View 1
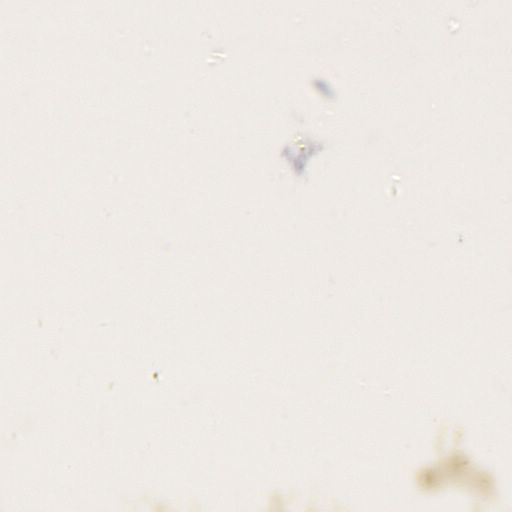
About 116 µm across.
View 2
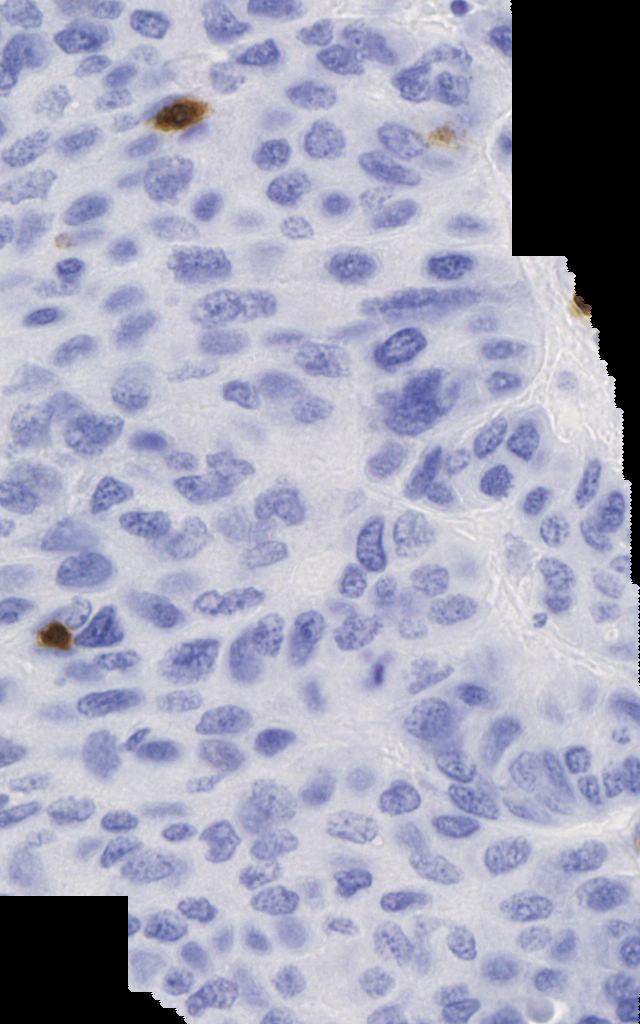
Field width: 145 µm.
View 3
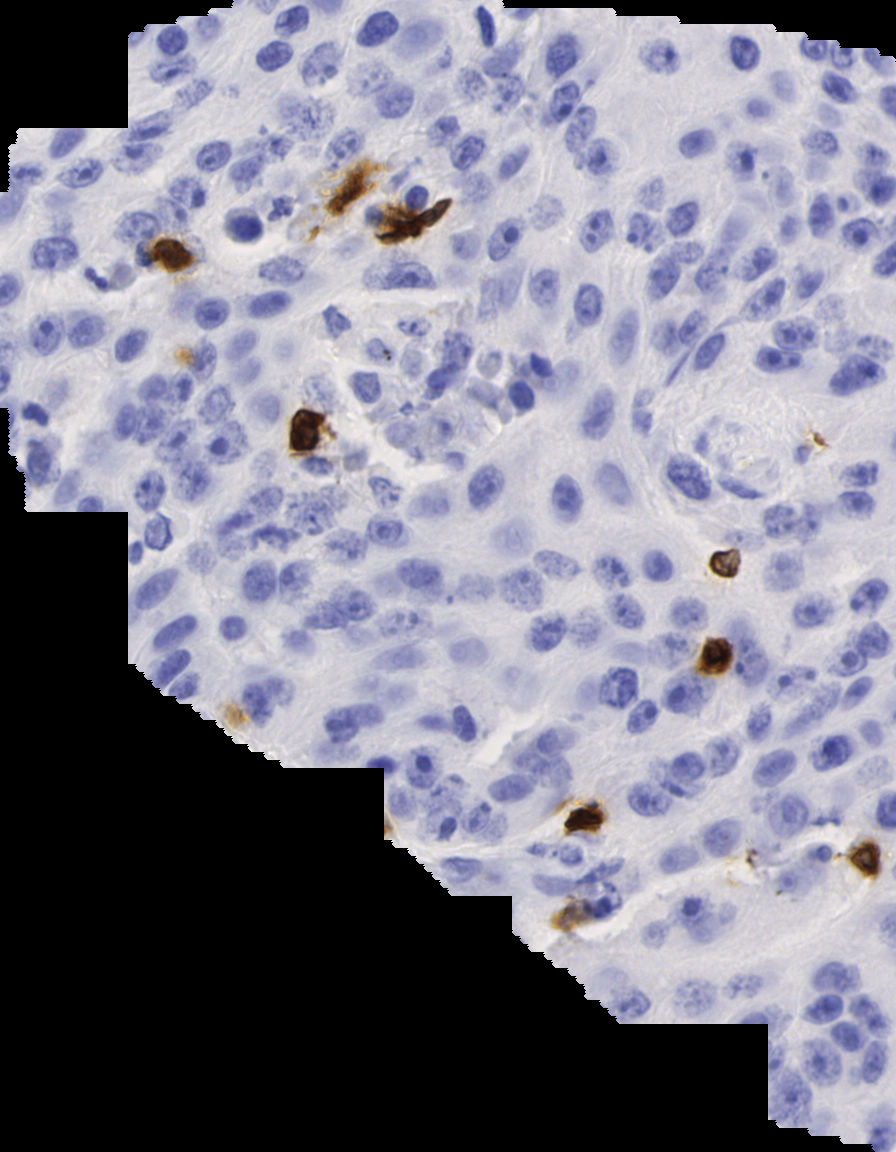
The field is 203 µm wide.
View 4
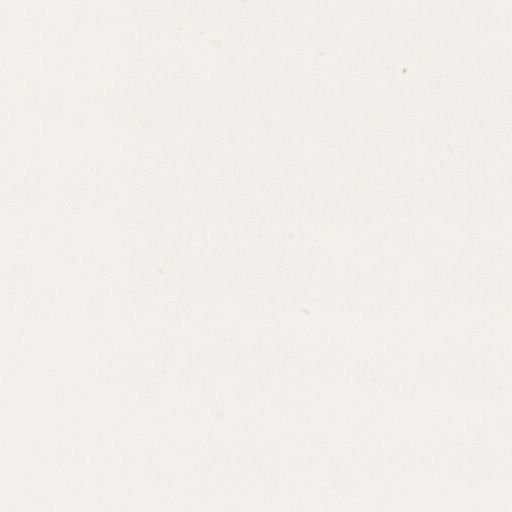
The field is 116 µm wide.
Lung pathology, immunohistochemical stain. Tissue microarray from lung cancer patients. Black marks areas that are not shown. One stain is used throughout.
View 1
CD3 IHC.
Labeled "background".
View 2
The field consists mainly of tumor tissue.
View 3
The field consists mainly of tumor tissue.
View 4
Tissue type: background.